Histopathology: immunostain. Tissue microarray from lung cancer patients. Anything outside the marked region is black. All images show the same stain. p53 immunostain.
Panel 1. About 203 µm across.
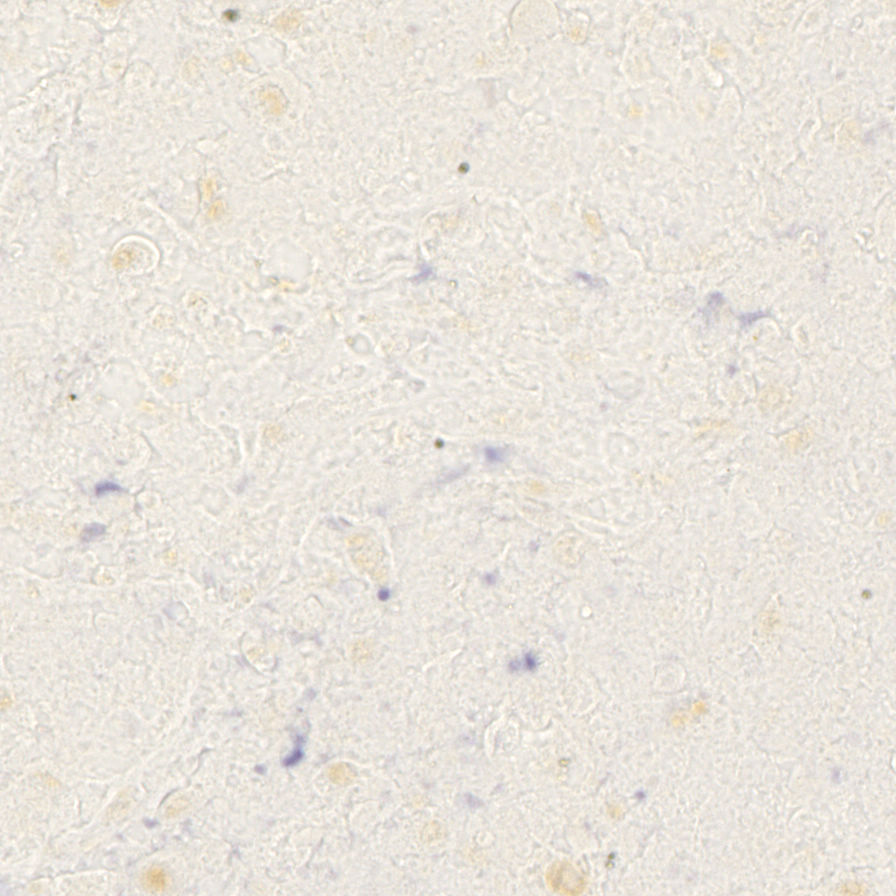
This field shows necrotic tissue.
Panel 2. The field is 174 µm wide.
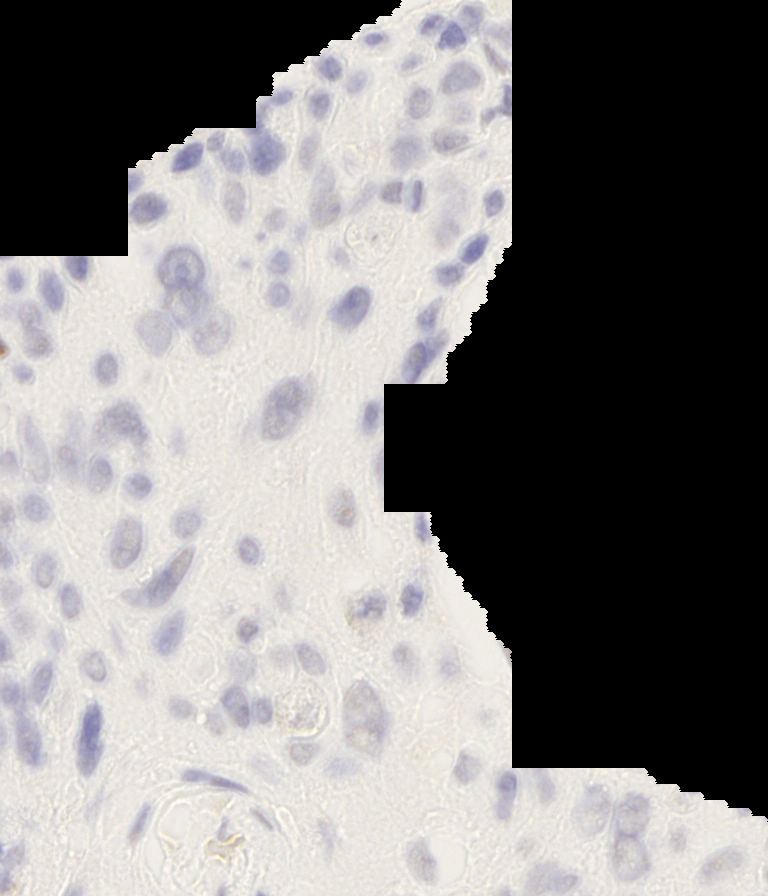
The field consists mainly of tumor.